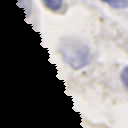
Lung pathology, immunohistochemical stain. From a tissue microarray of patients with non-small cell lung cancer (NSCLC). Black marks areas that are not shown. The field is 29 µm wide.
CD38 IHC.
{"tissue": "alveoli"}